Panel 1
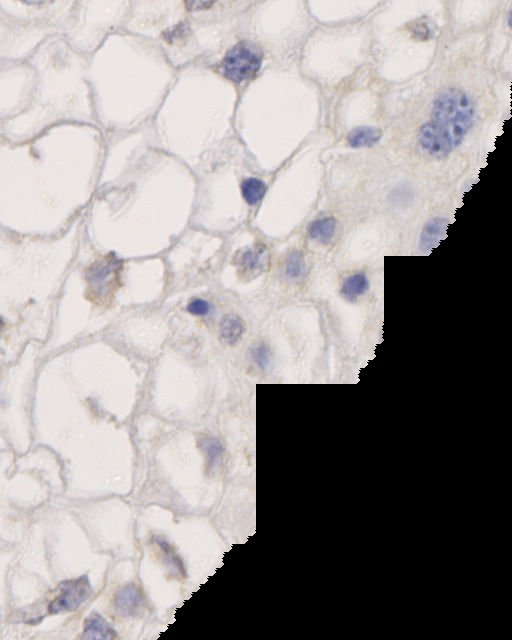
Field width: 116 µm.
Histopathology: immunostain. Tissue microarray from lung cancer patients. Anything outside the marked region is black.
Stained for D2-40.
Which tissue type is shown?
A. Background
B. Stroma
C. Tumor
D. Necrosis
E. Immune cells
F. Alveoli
C. Tumor
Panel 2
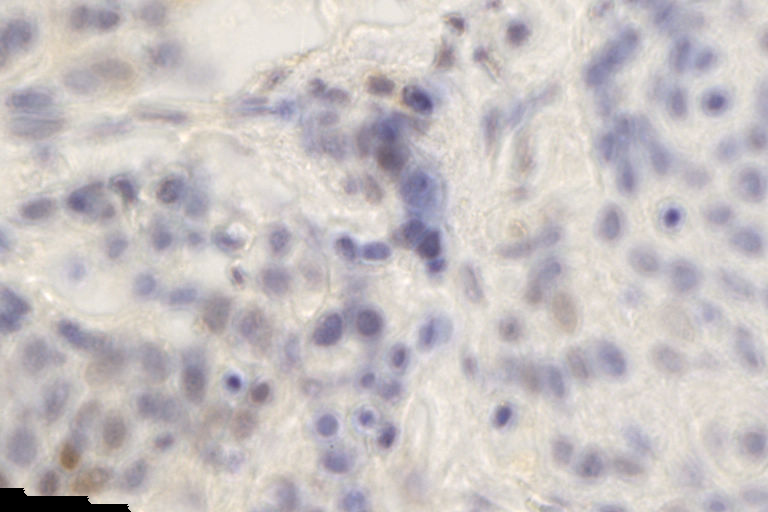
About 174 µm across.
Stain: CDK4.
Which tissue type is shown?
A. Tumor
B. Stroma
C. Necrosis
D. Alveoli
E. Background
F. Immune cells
A. Tumor